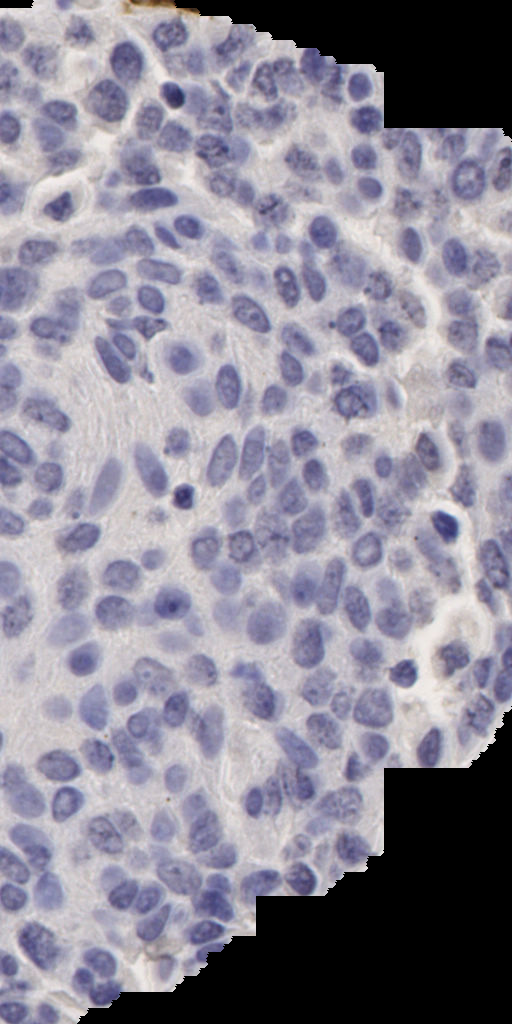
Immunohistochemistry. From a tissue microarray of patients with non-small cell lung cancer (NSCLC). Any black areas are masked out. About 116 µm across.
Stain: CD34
Tissue: tumor